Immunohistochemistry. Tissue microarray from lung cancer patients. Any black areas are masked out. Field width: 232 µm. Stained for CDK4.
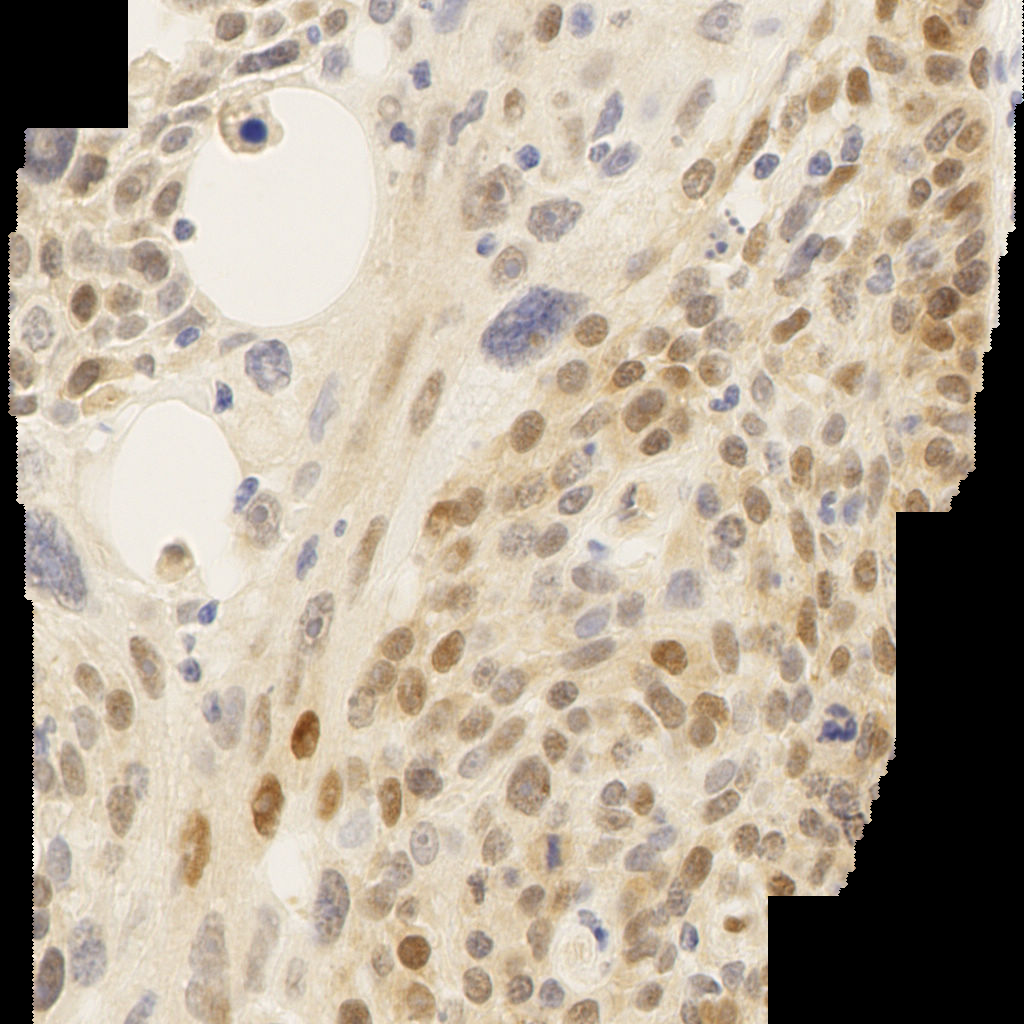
The region was marked as tumor.